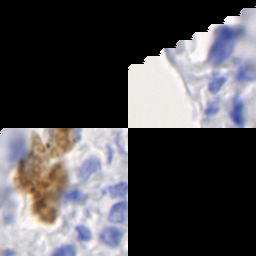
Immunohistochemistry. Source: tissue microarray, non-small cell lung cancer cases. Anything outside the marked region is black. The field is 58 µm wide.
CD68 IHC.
Alveoli.